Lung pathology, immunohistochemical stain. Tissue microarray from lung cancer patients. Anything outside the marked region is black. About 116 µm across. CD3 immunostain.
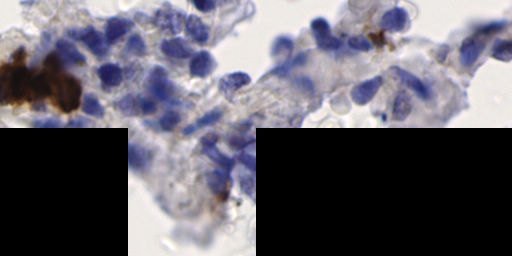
Tissue: alveoli